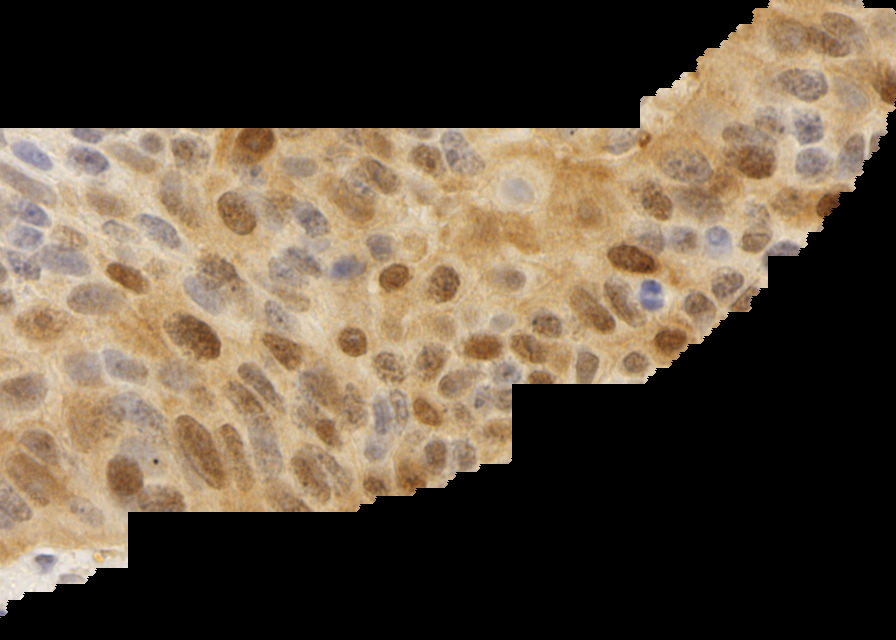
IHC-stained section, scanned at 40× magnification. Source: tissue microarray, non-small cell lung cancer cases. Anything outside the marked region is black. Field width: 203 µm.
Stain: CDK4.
Tumor tissue.